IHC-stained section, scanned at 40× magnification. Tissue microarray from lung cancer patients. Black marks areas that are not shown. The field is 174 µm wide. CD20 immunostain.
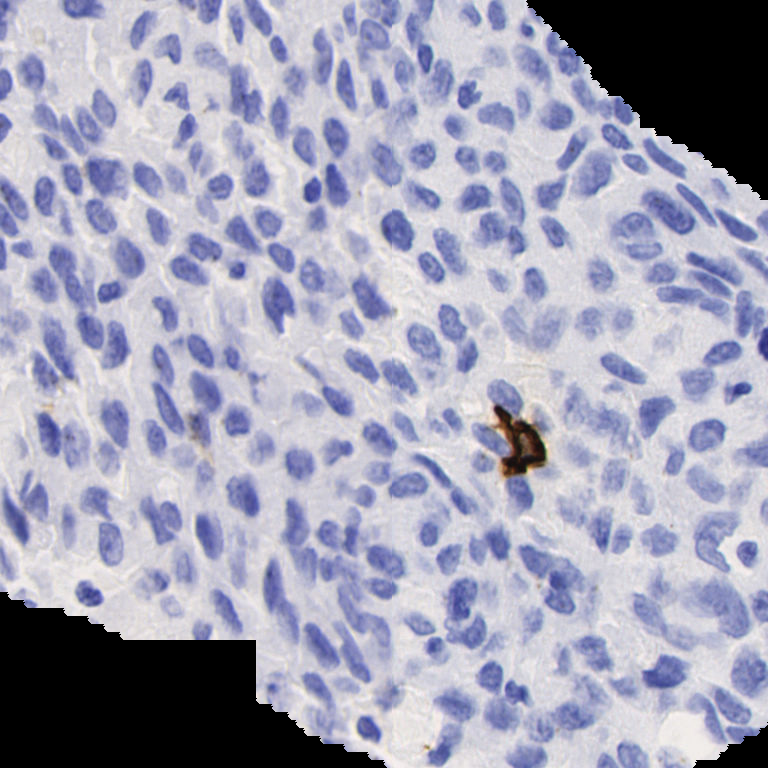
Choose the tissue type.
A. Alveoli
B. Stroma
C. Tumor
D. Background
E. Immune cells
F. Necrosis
C. Tumor